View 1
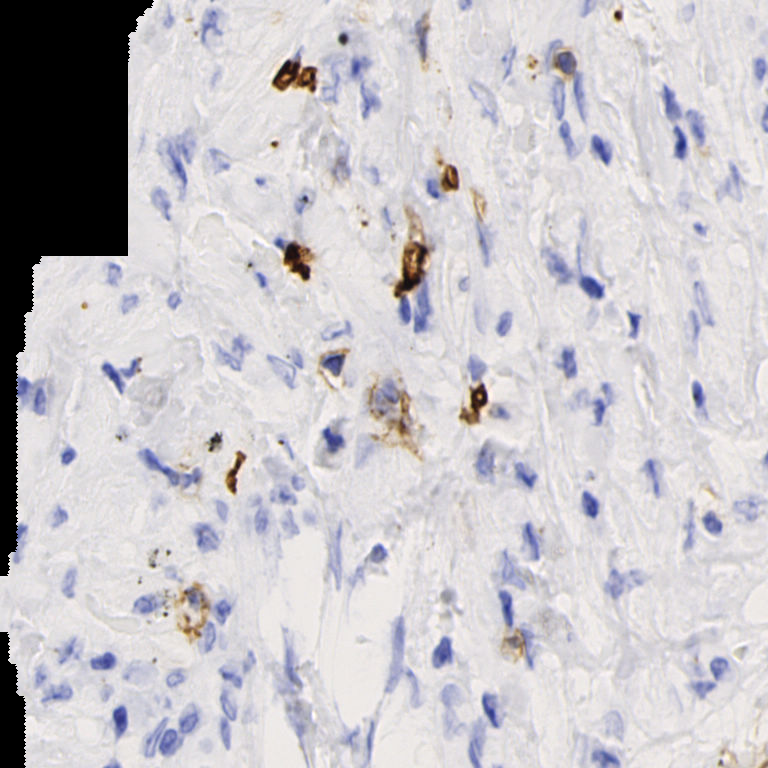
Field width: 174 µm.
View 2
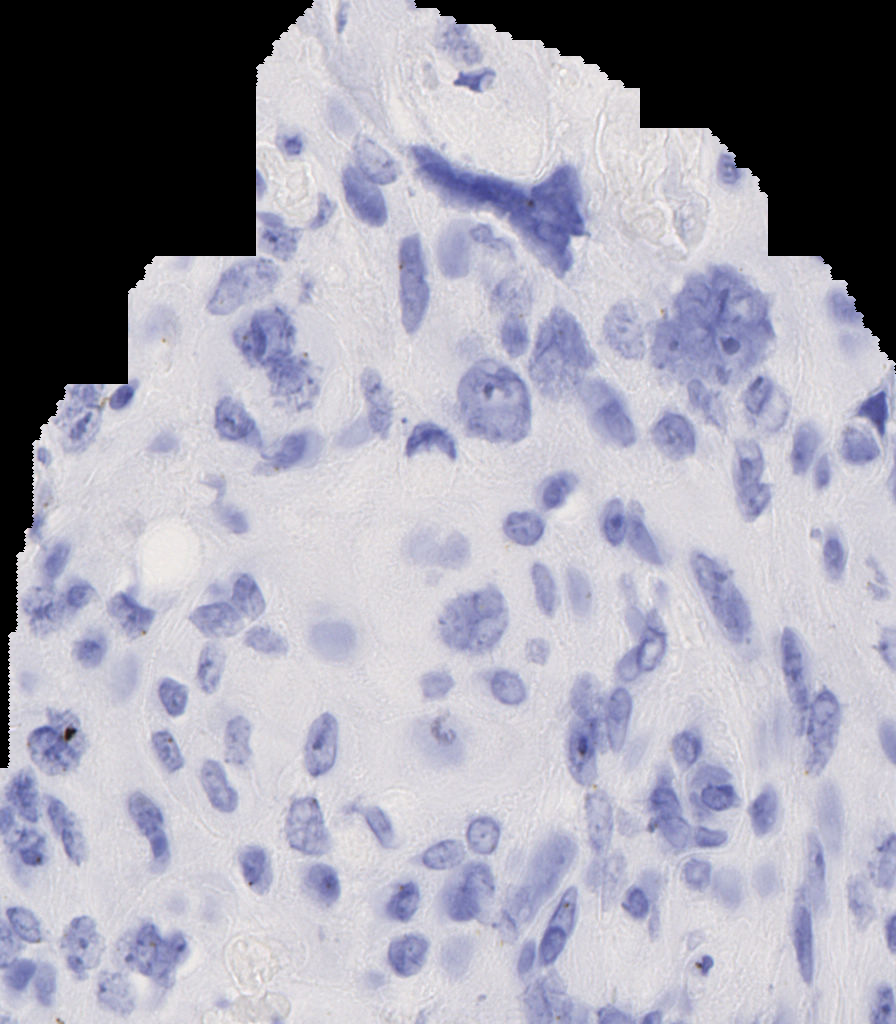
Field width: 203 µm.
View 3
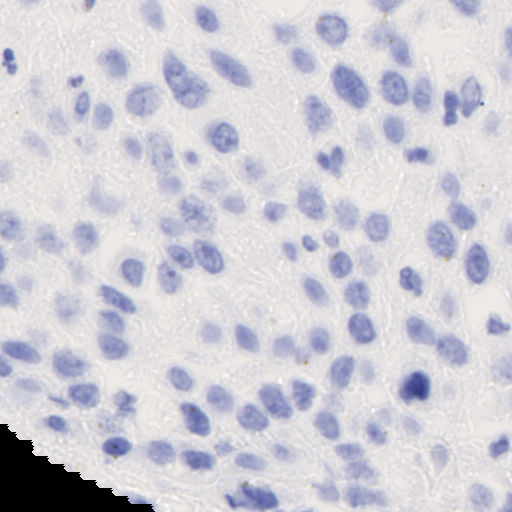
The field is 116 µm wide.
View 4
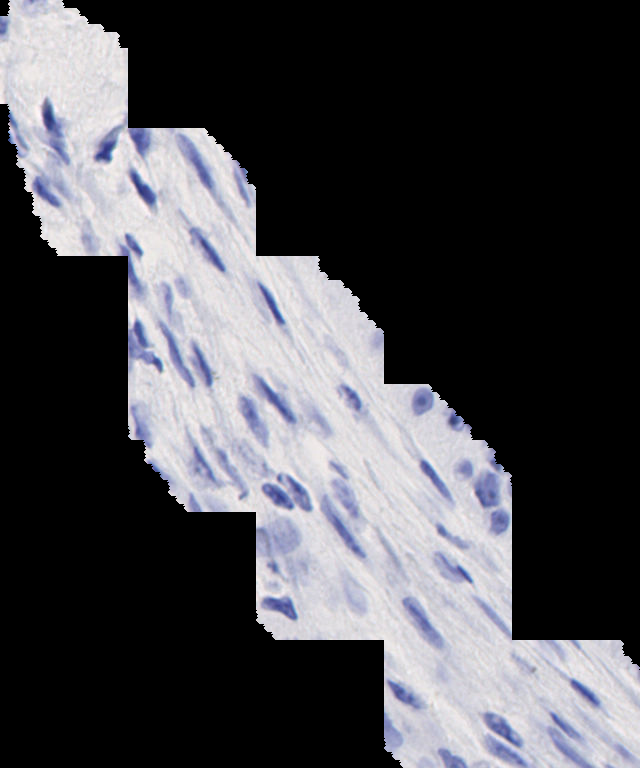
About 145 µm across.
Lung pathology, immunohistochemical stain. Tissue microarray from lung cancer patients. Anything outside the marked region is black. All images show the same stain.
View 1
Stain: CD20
Tissue: stroma
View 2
Tissue: tumor
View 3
Tissue: tumor
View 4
Tissue: stroma